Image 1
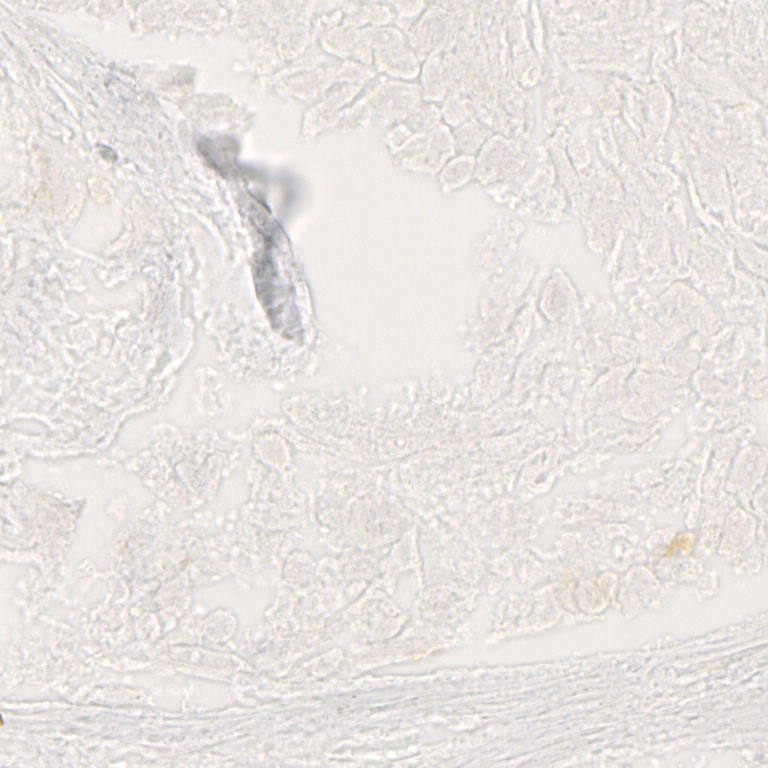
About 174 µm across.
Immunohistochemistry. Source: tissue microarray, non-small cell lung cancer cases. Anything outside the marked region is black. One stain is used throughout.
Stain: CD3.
{"tissue": "necrosis"}
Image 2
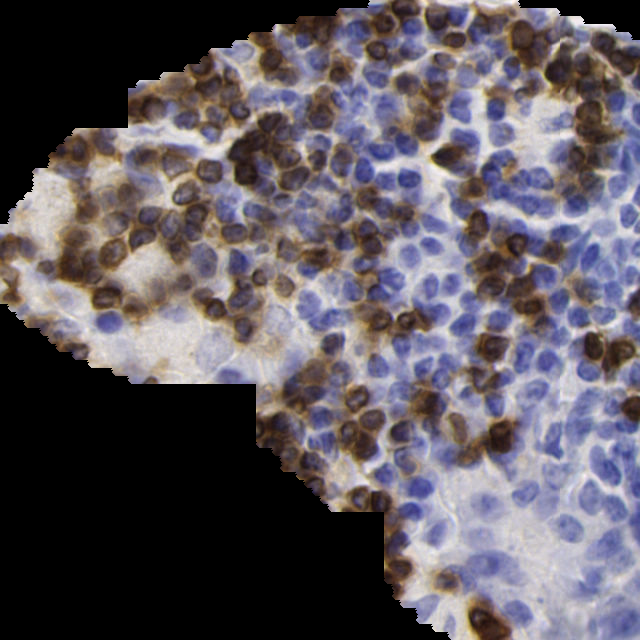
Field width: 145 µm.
{"tissue": "immune cells"}